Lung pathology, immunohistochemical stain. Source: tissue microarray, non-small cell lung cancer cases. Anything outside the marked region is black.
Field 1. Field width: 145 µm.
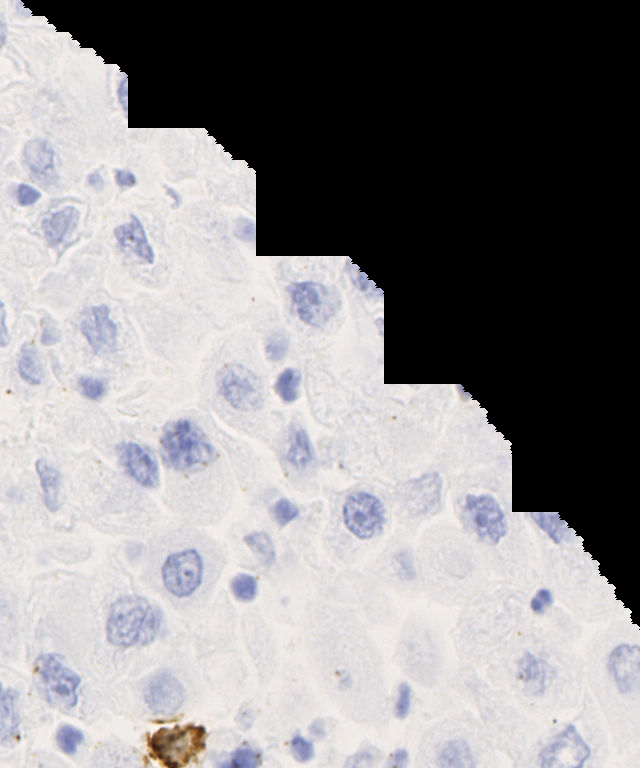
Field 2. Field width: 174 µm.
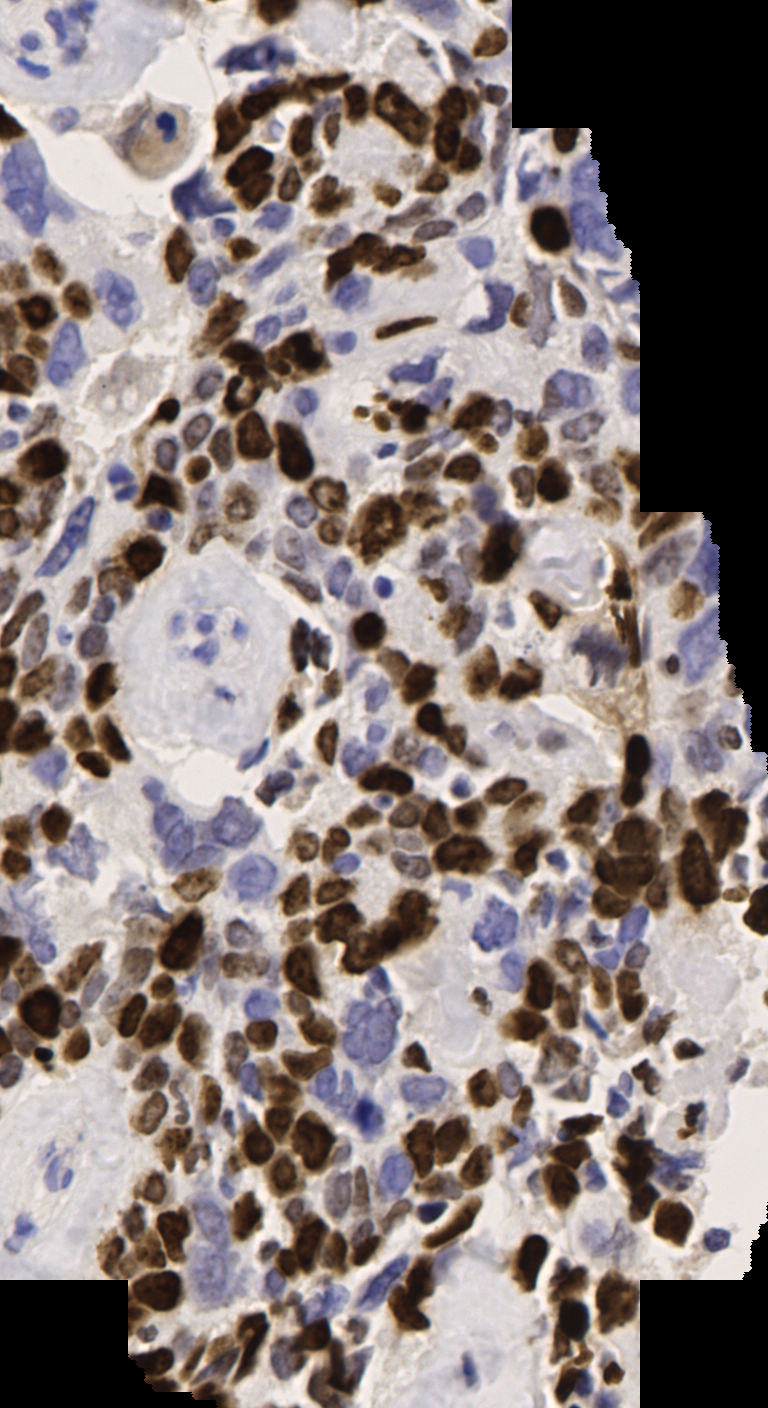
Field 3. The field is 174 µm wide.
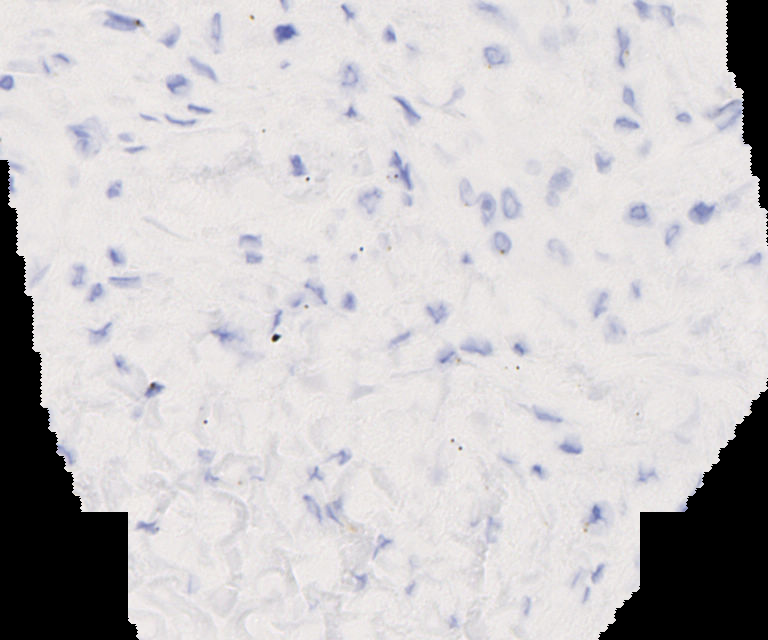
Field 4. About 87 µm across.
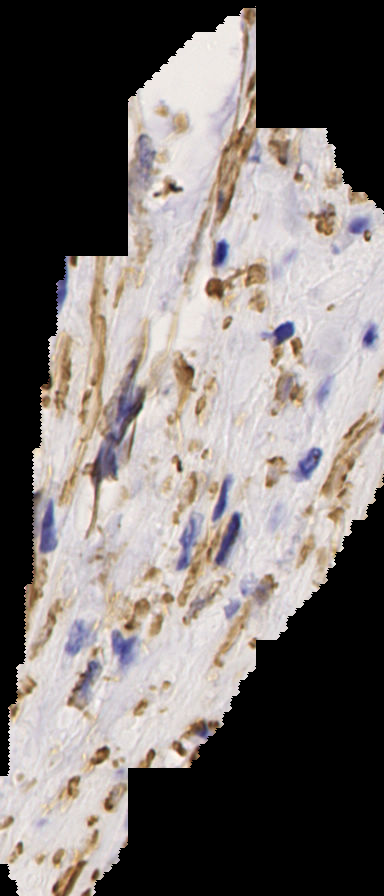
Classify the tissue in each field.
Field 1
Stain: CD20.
Tumor cells.
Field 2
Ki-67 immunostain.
Tumor cells.
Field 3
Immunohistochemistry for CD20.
Stromal tissue.
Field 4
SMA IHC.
Stromal tissue.